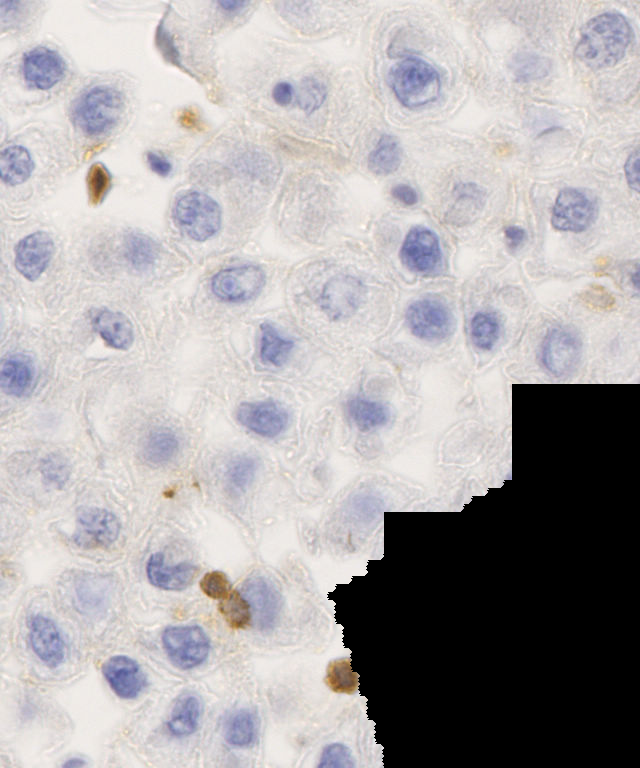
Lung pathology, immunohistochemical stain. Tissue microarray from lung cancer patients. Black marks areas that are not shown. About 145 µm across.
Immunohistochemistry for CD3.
{"tissue": "tumor"}